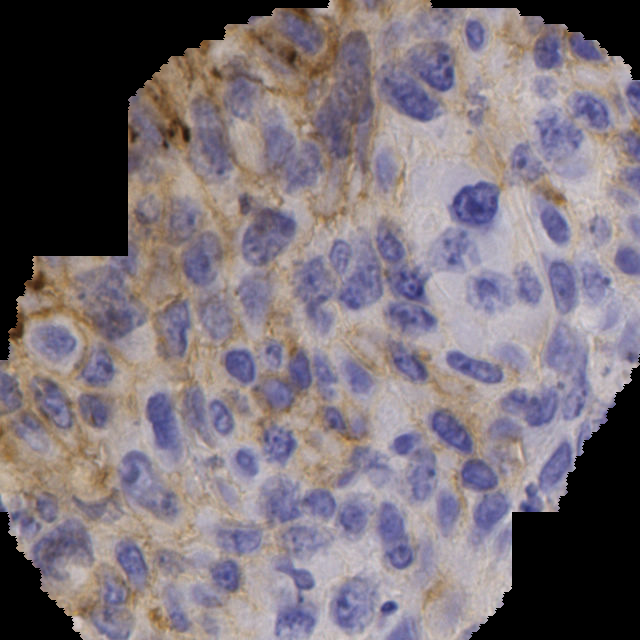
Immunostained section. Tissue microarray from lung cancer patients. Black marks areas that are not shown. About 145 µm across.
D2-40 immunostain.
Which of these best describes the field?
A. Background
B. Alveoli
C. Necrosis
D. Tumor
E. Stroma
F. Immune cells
D. Tumor